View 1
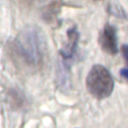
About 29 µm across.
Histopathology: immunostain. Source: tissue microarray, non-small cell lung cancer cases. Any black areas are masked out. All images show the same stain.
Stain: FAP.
{"tissue": "alveoli"}
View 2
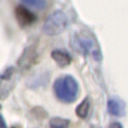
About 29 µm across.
{"tissue": "alveoli"}